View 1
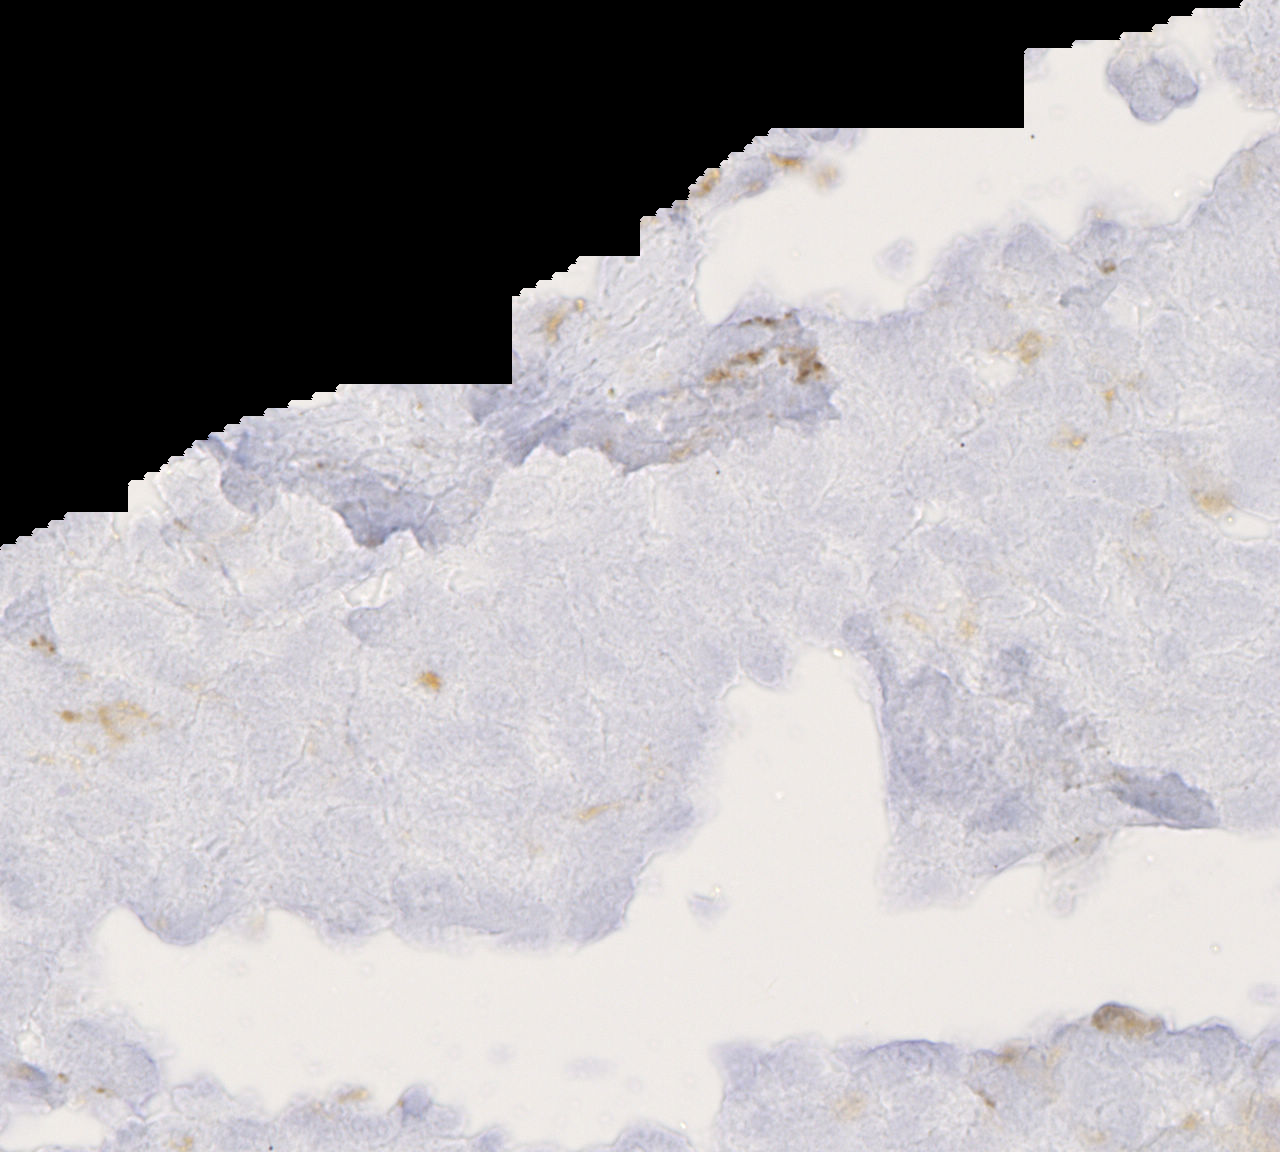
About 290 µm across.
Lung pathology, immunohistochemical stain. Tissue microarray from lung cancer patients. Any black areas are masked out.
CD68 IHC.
Necrosis.
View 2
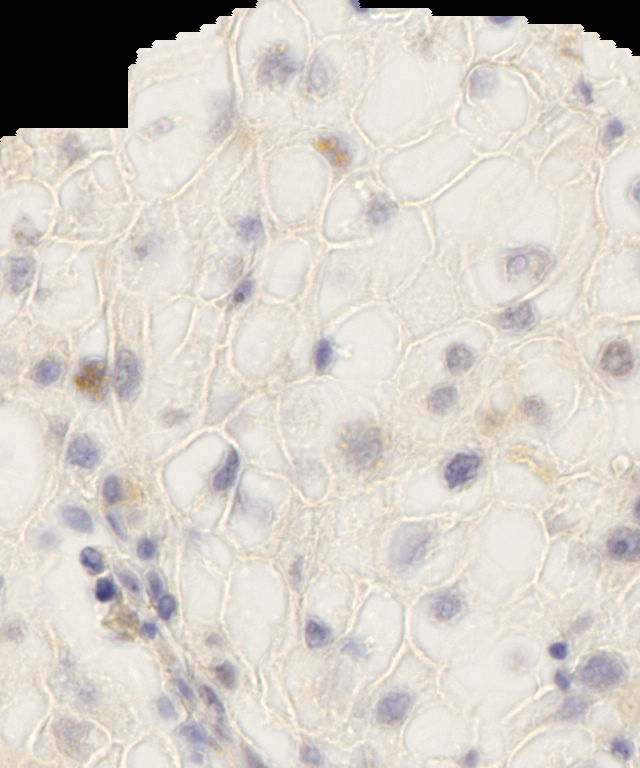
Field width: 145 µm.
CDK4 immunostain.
The field consists mainly of tumor.